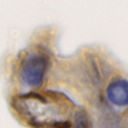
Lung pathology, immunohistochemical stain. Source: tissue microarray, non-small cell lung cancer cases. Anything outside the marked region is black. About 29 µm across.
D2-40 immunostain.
{"tissue": "alveoli"}